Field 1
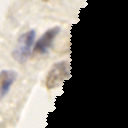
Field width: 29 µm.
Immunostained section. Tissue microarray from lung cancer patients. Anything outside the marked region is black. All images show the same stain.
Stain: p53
Tissue: alveoli
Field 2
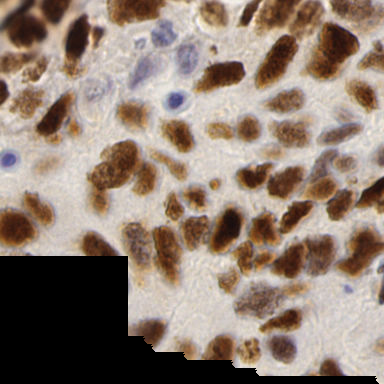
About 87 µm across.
Tissue: tumor
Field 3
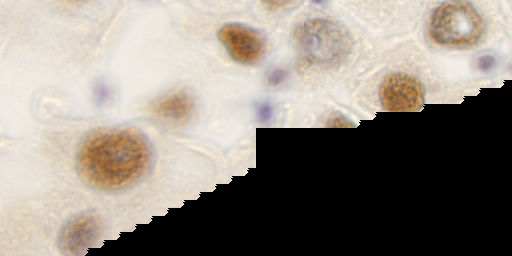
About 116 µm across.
Tissue: tumor
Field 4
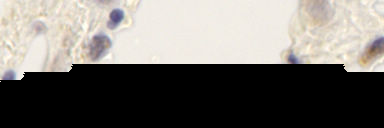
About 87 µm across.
Tissue: alveoli
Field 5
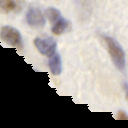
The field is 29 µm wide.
Tissue: stroma
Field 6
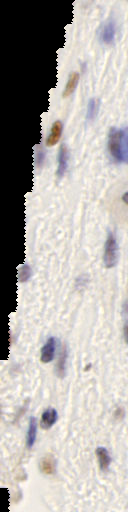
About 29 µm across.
Tissue: stroma